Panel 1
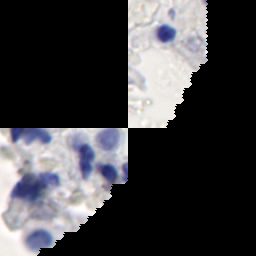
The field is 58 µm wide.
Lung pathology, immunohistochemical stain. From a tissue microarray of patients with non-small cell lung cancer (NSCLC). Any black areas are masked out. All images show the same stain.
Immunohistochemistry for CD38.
{"tissue": "alveoli"}
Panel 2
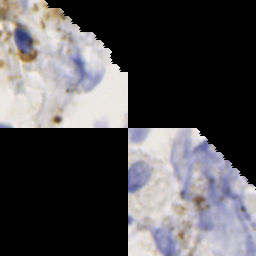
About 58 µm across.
{"tissue": "alveoli"}